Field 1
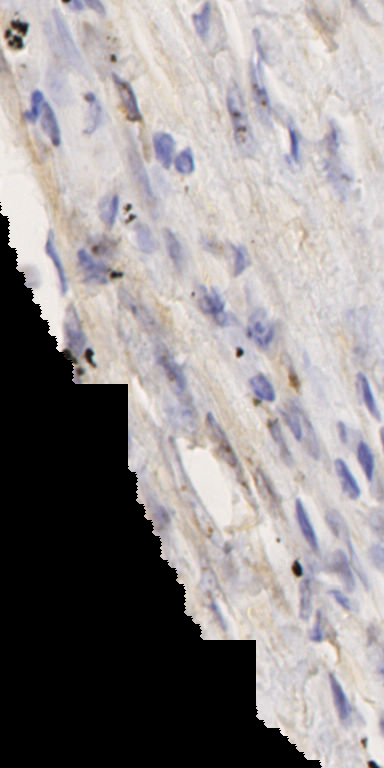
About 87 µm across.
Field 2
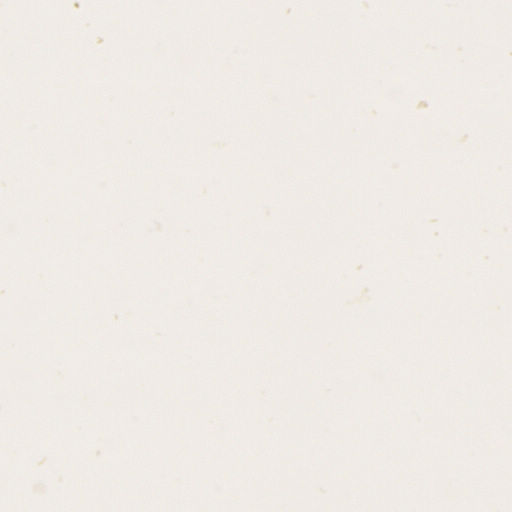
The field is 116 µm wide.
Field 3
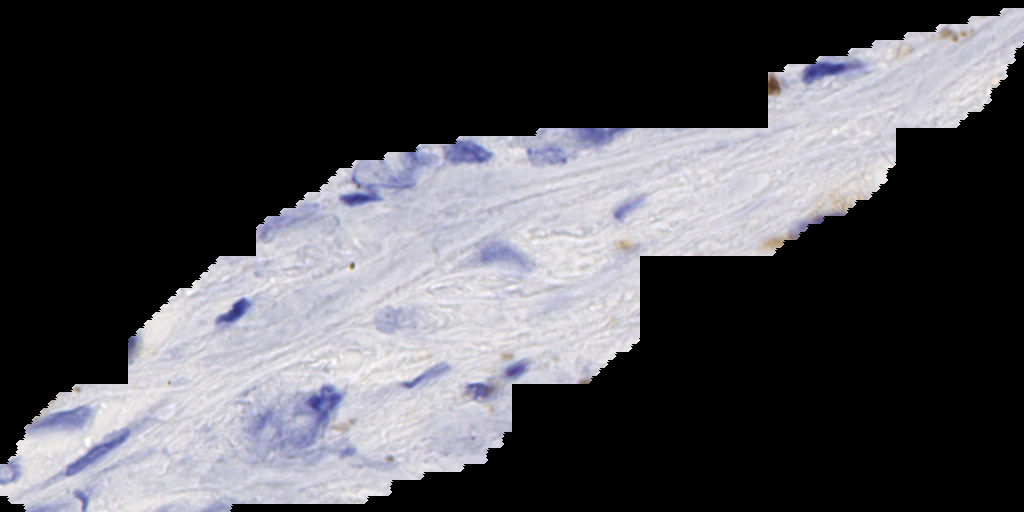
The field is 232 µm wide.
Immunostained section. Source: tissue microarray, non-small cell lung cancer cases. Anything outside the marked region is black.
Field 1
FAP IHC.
{"tissue": "stroma"}
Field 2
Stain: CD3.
{"tissue": "background"}
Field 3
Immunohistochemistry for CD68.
{"tissue": "stroma"}